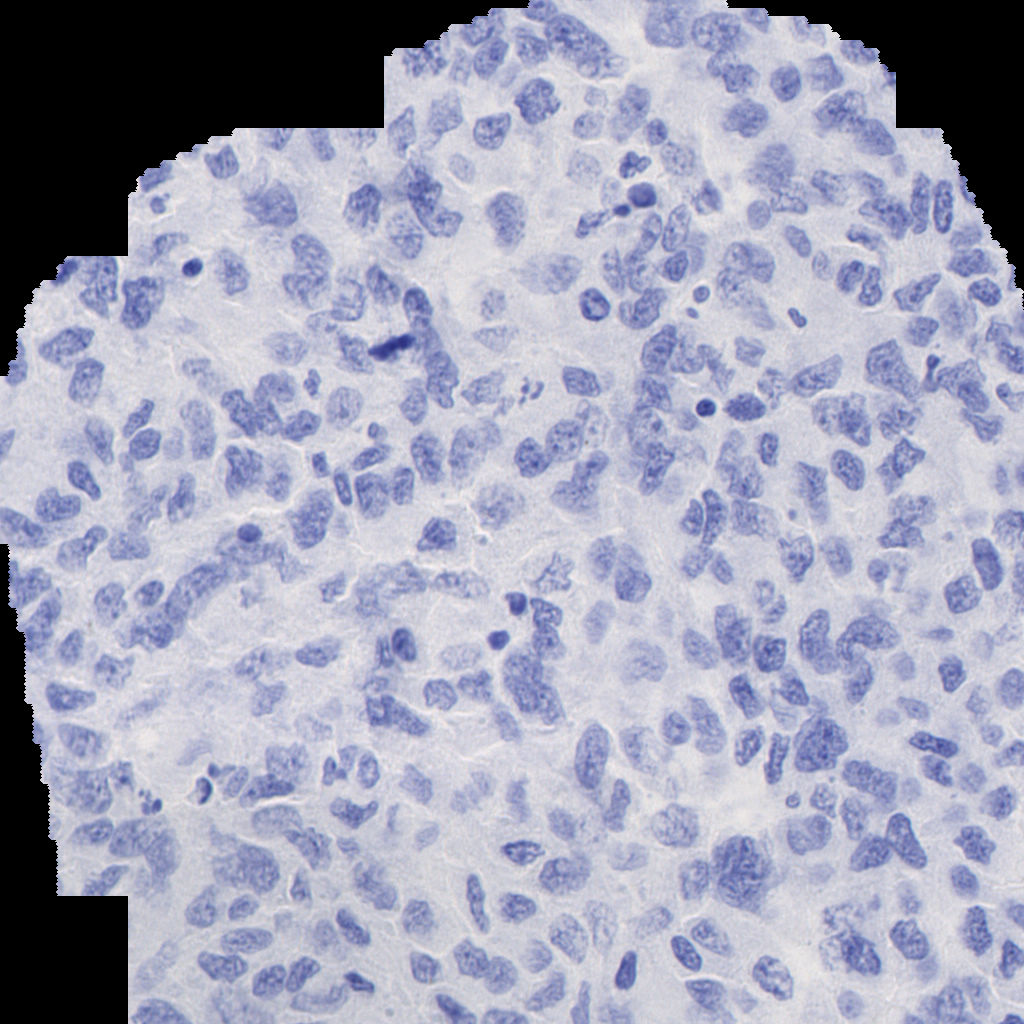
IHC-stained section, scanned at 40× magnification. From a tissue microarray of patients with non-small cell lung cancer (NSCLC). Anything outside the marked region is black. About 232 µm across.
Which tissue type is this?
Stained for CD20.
Tumor cells.